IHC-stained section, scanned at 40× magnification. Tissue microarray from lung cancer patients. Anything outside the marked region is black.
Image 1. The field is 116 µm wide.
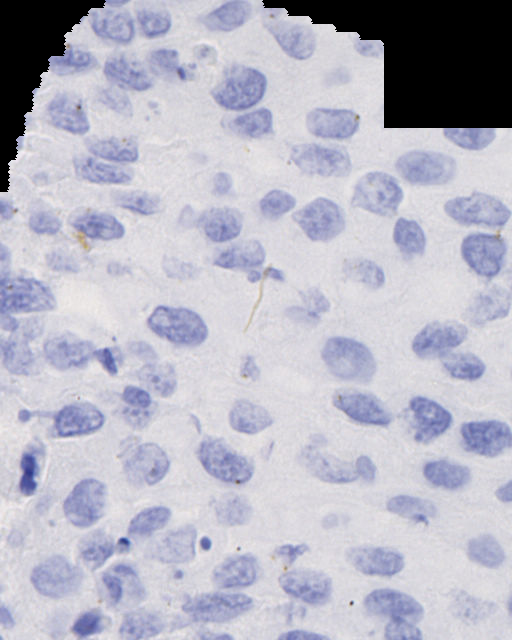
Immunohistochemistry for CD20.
{"tissue": "tumor"}
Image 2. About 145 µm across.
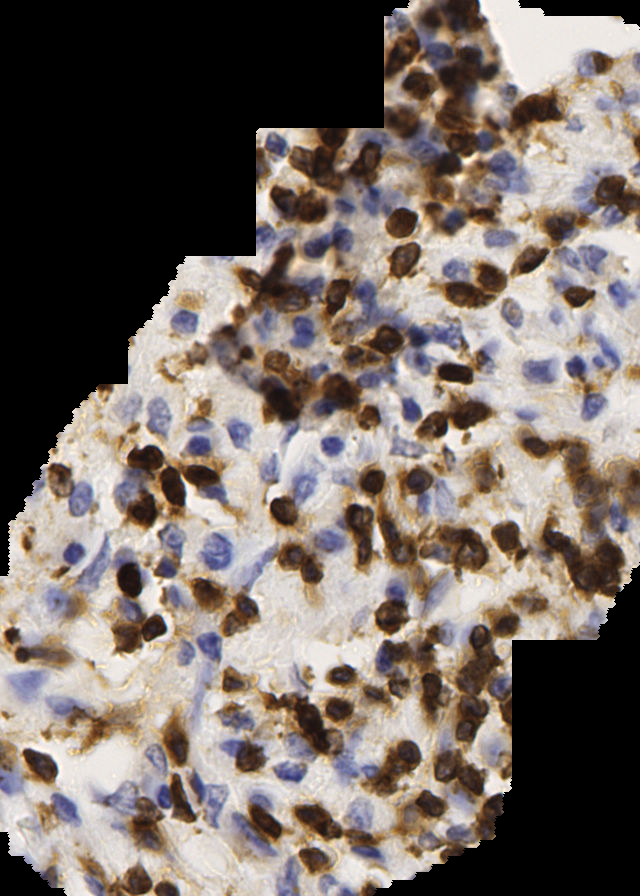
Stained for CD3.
{"tissue": "immune cells"}
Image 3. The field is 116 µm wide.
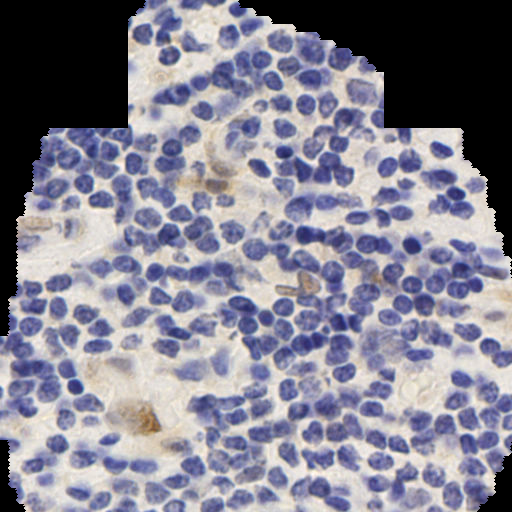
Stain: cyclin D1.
{"tissue": "immune cells"}
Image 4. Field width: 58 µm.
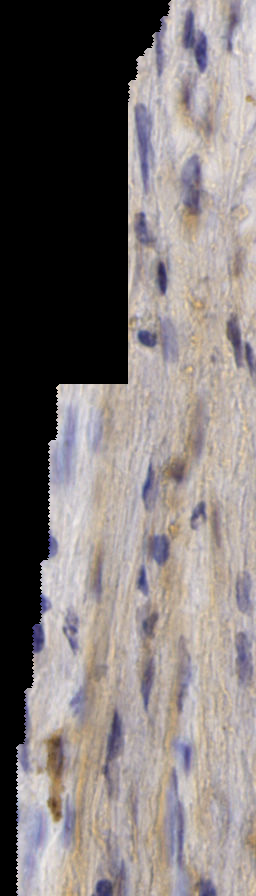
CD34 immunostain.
{"tissue": "stroma"}